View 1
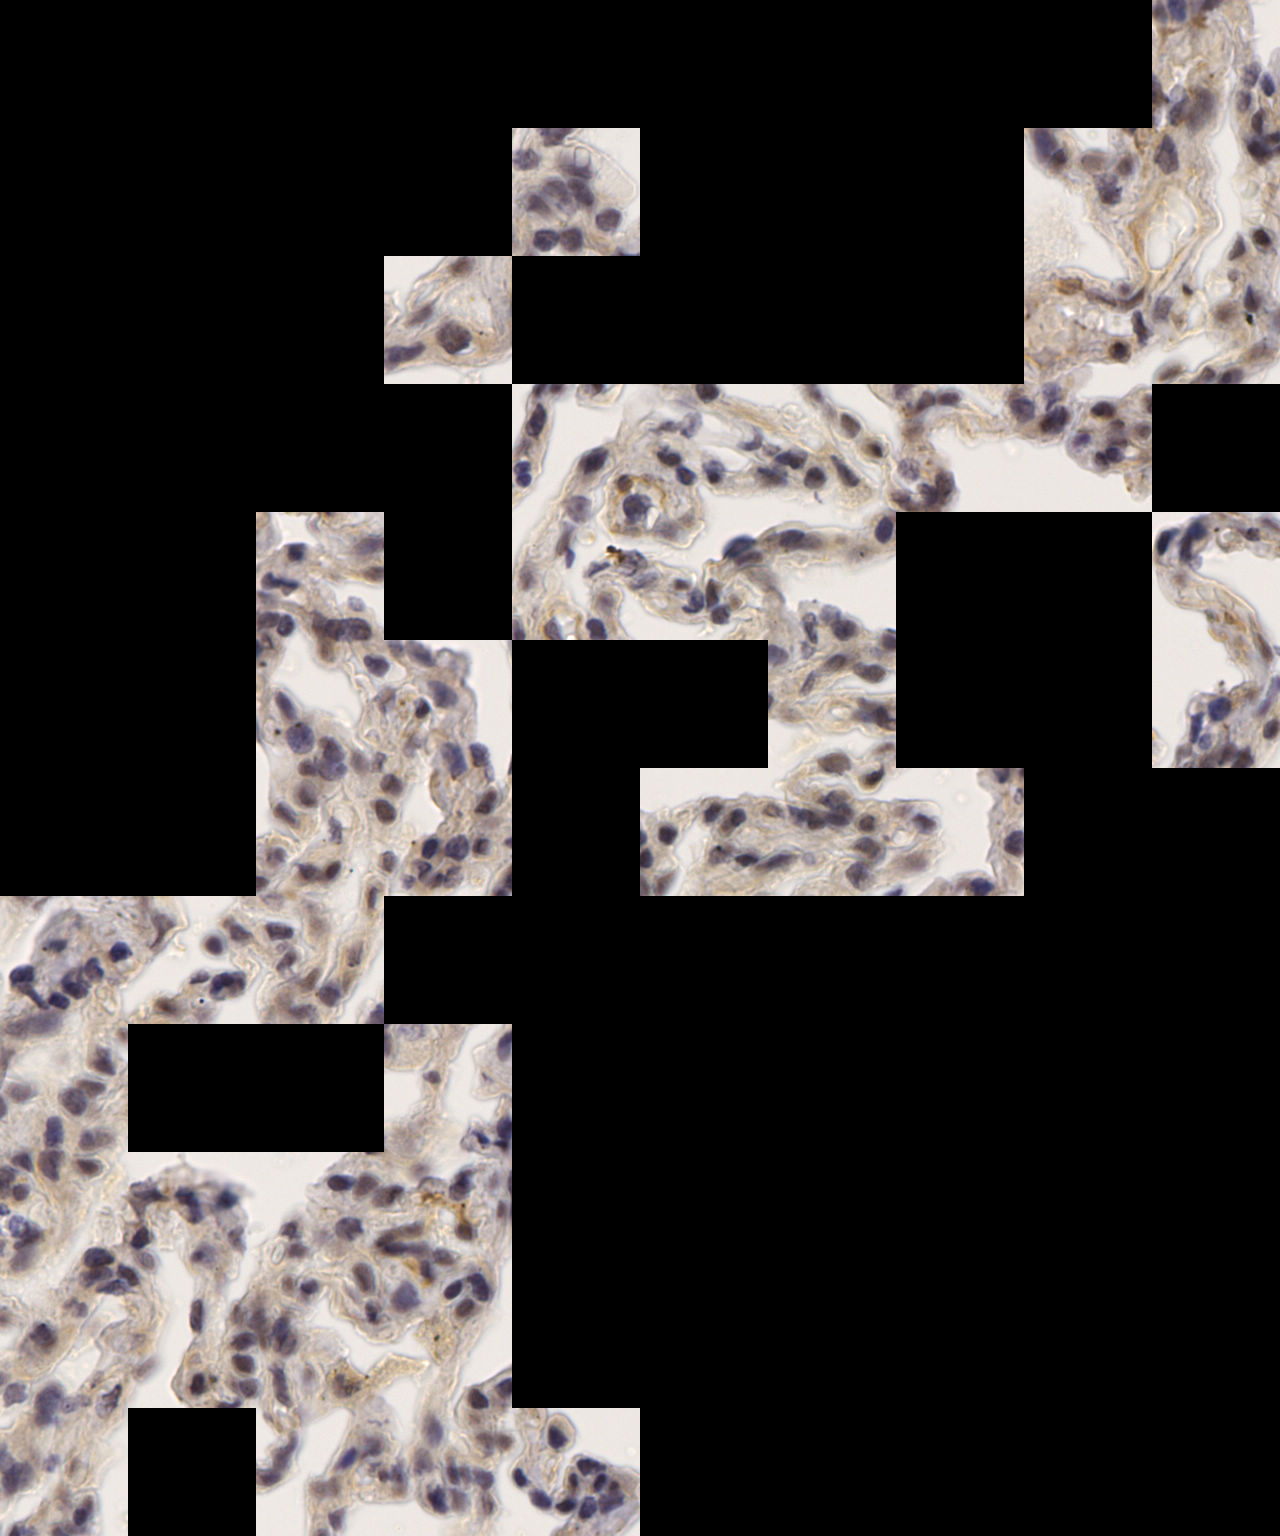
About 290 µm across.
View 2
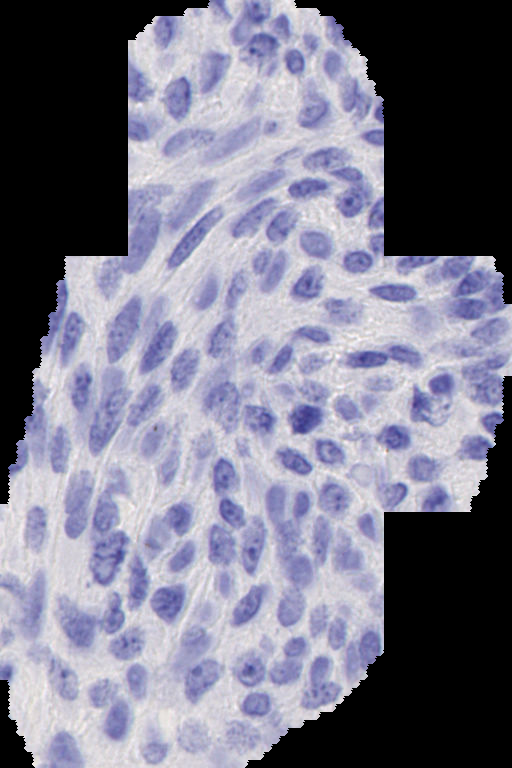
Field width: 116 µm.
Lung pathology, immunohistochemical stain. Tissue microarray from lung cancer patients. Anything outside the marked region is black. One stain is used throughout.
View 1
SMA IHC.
The region was marked as alveolar tissue.
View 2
Tumor.